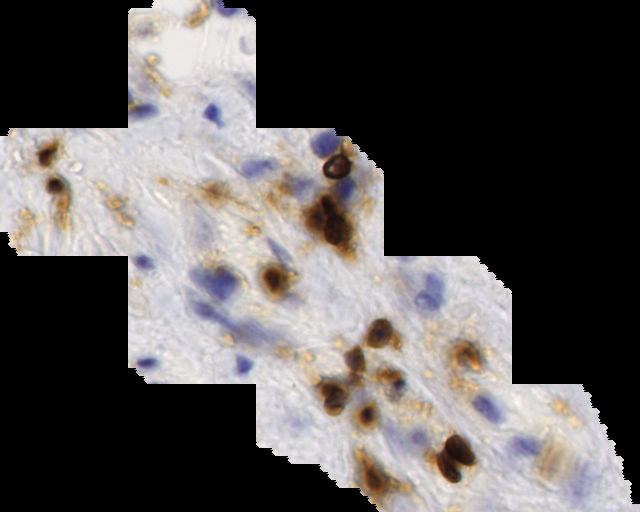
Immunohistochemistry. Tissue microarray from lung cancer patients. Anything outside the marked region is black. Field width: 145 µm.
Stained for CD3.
The field consists mainly of stroma.